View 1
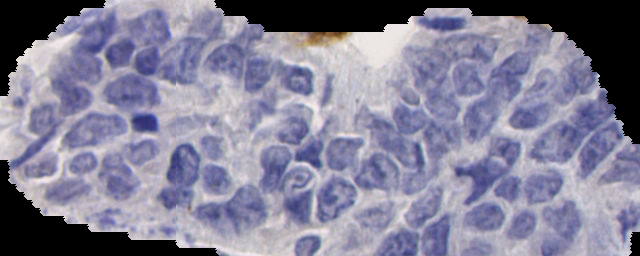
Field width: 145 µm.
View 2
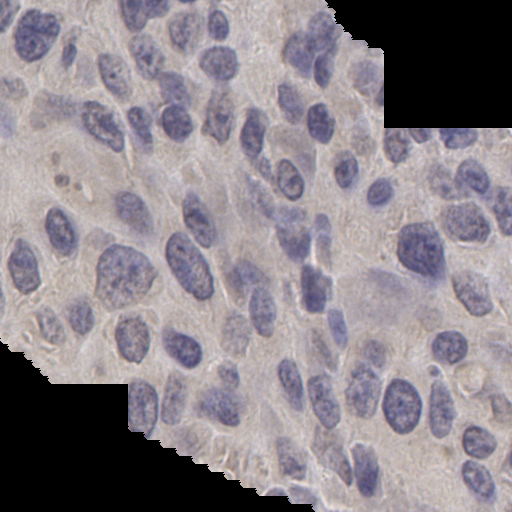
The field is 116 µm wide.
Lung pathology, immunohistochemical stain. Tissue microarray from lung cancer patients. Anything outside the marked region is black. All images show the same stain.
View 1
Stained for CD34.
This field shows tumor cells.
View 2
Predominantly tumor cells.